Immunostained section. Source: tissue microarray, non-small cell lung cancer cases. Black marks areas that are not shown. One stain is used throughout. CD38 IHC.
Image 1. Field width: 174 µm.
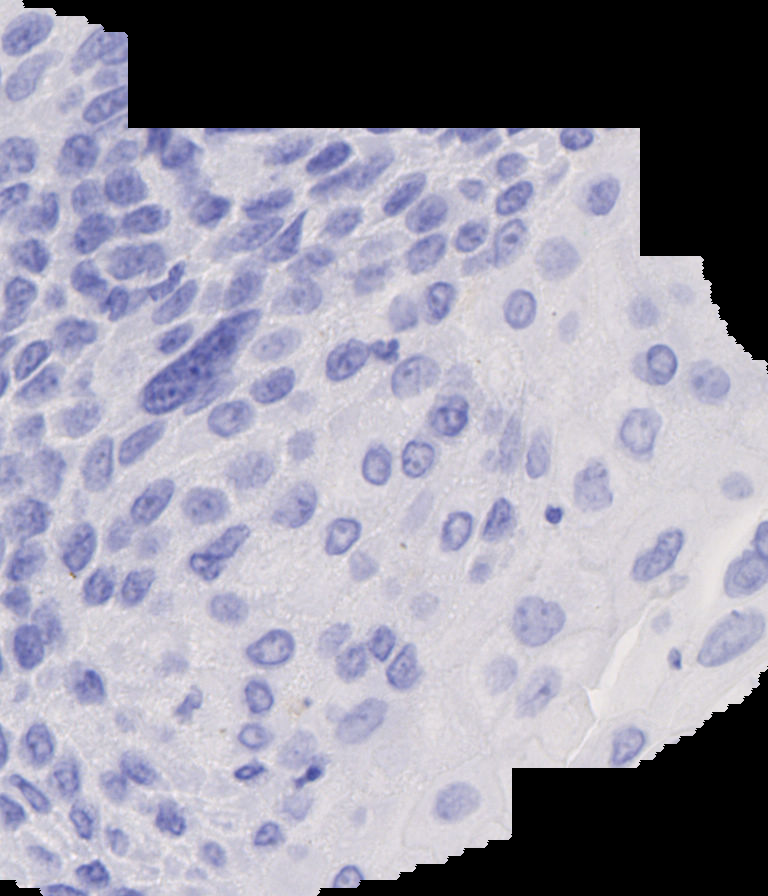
This field shows tumor cells.
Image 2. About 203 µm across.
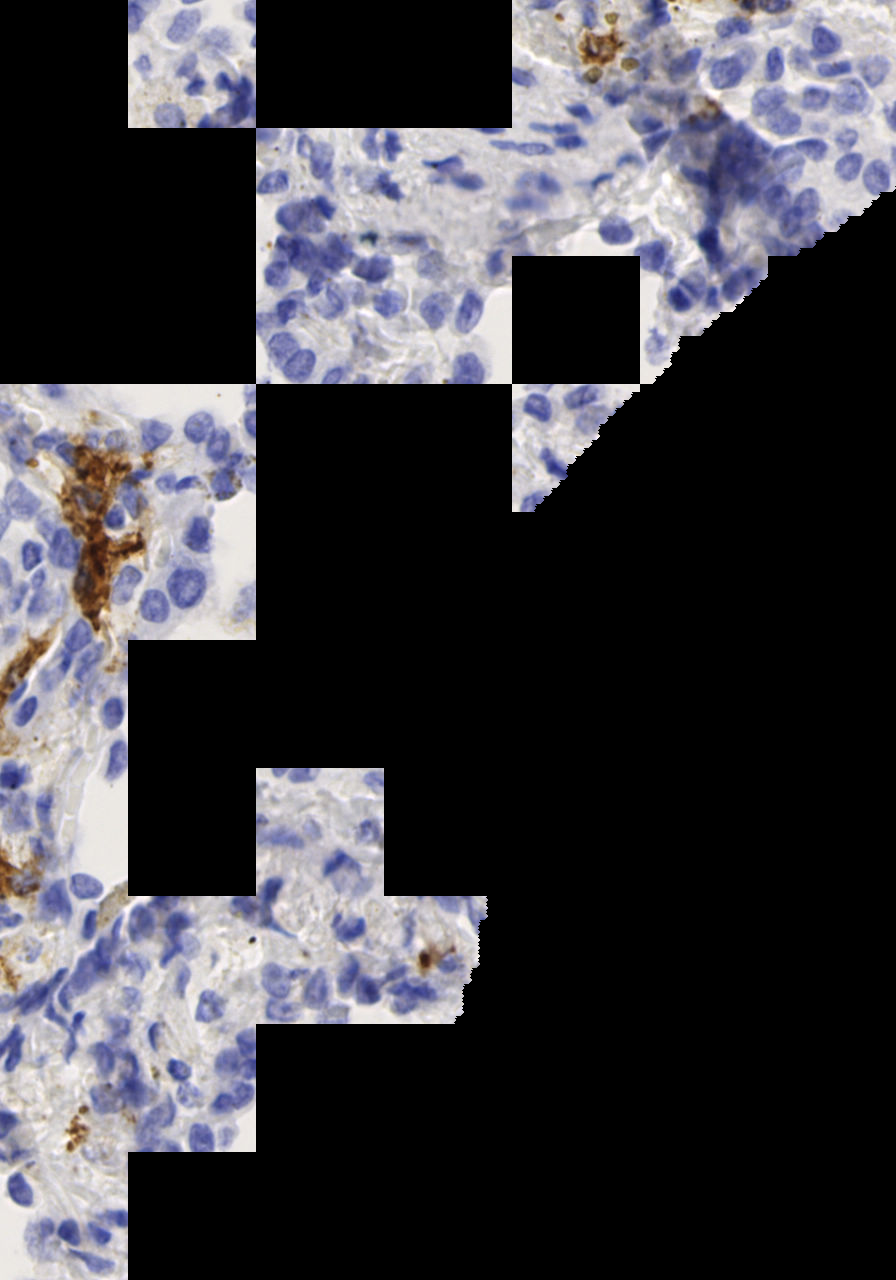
Tissue type: alveoli.
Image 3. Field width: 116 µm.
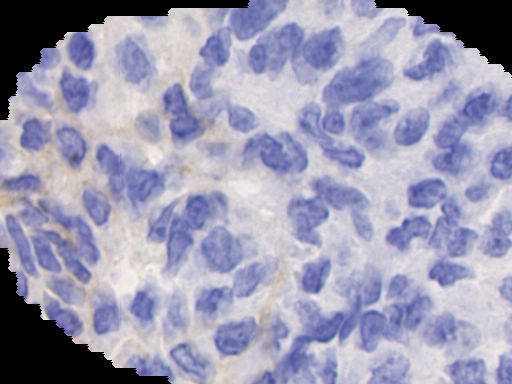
Predominantly tumor cells.